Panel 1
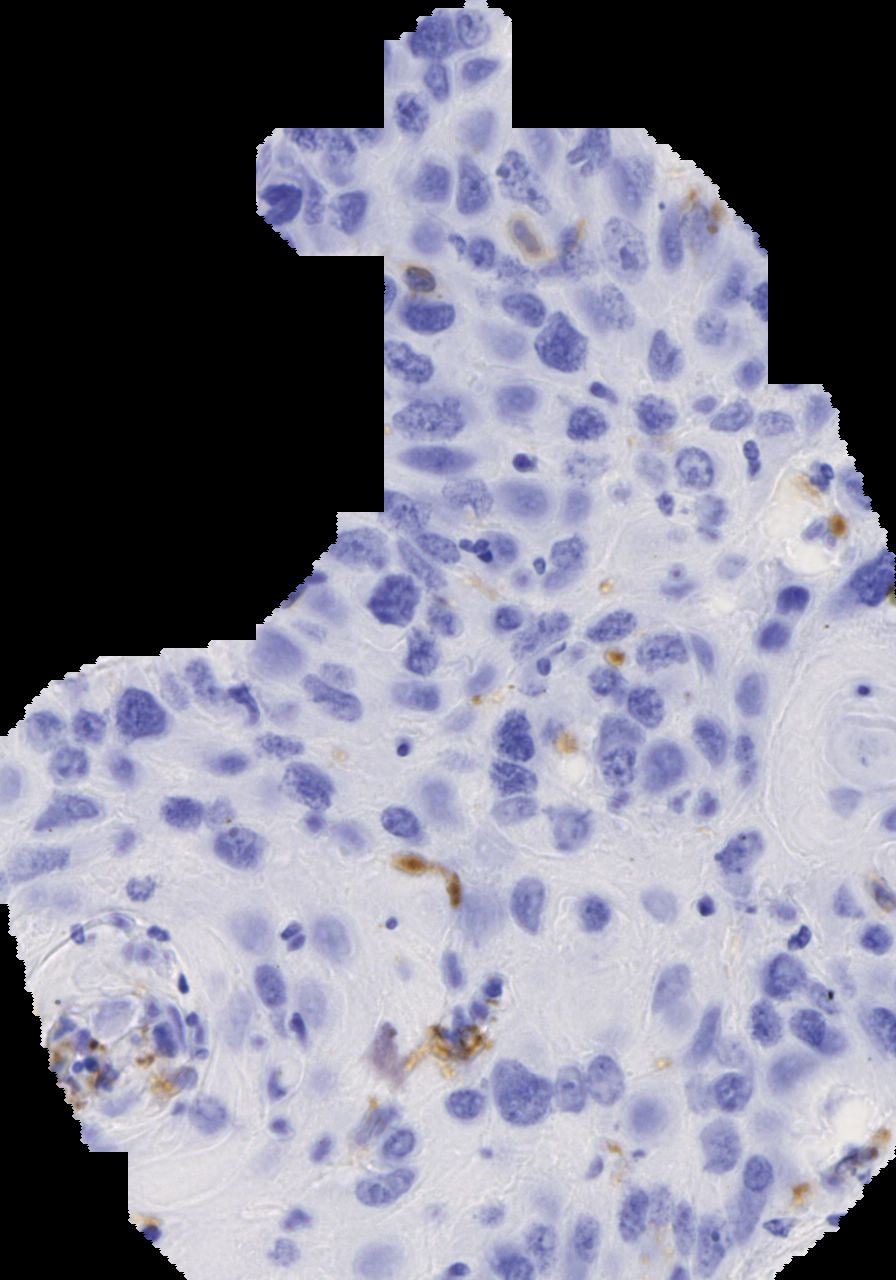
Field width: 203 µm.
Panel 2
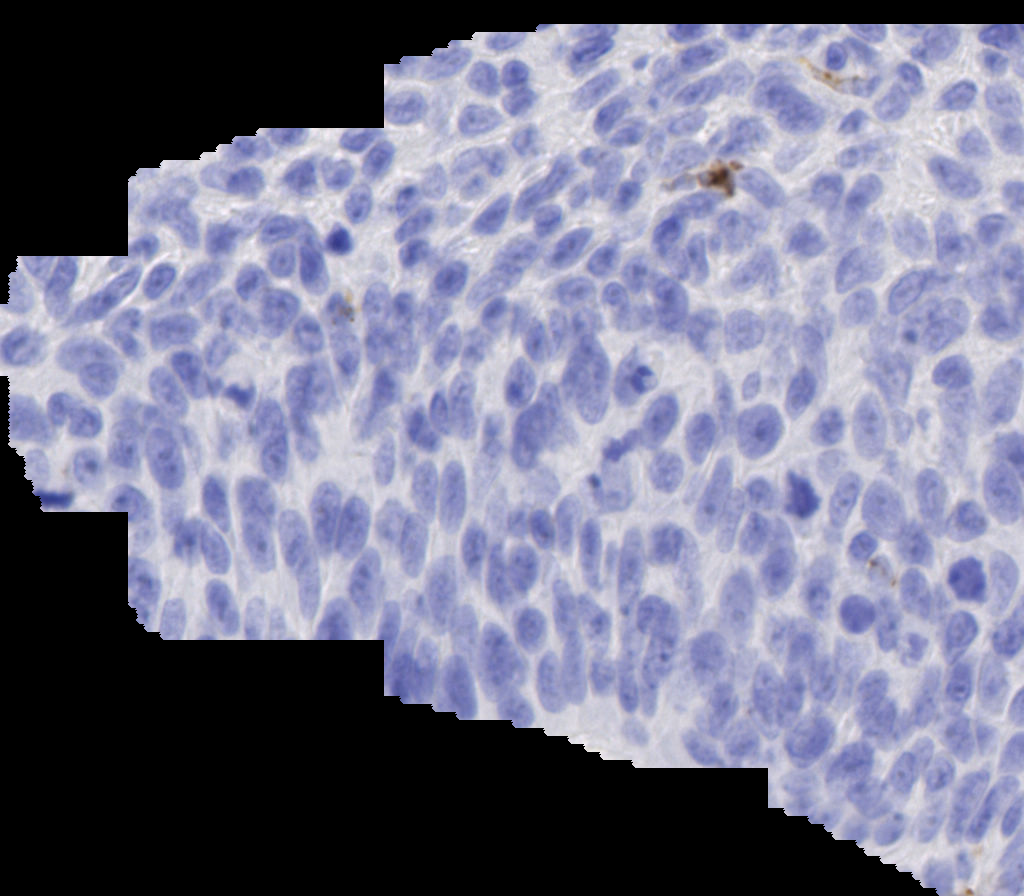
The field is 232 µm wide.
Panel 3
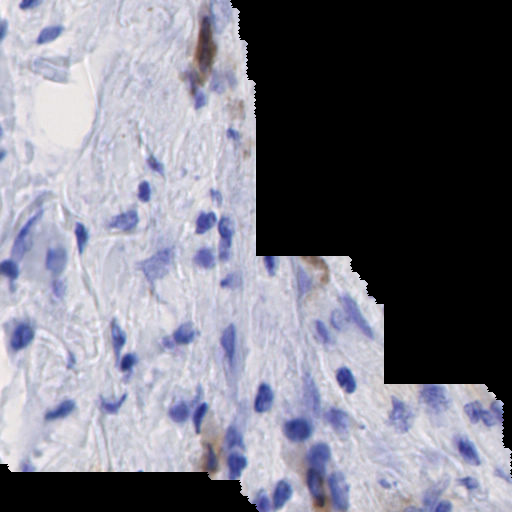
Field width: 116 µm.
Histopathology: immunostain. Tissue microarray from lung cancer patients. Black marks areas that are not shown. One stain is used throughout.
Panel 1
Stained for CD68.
The region was marked as tumor.
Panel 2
Tissue type: tumor.
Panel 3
Predominantly stromal tissue.